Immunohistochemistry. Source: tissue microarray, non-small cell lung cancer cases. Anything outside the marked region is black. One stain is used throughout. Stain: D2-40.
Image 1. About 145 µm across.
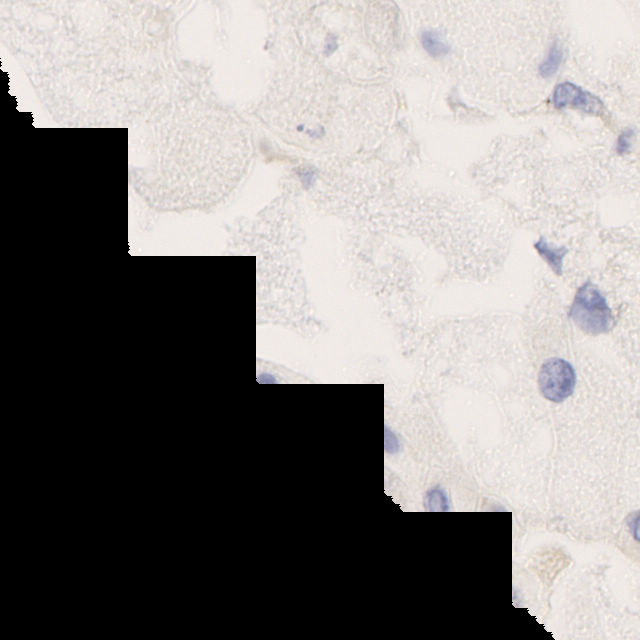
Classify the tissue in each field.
Tumor tissue.
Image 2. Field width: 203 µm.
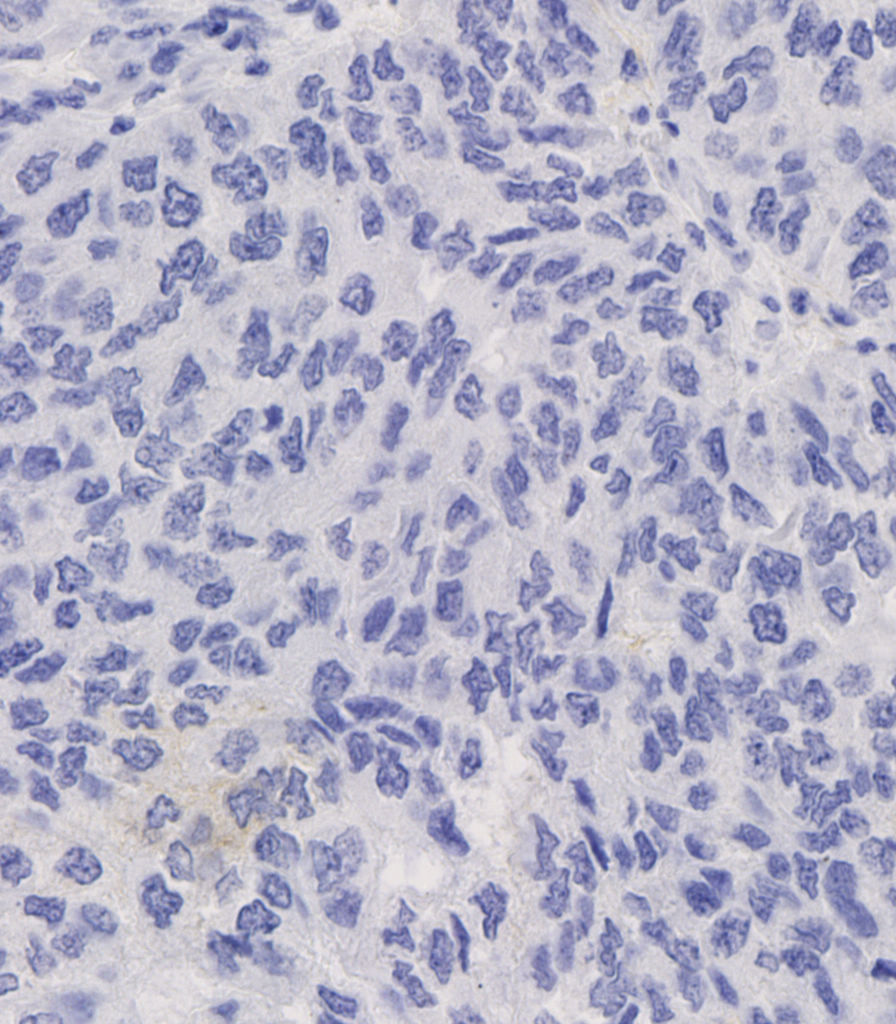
Tumor tissue.
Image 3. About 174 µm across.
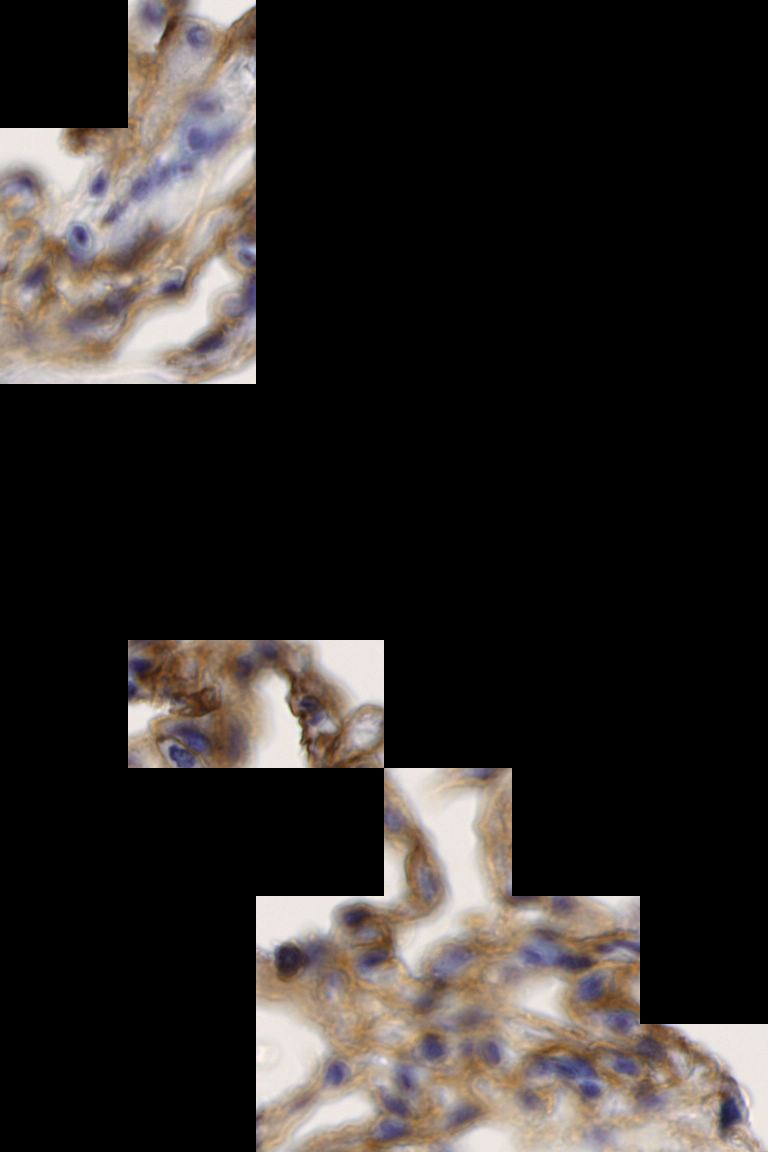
Alveoli.